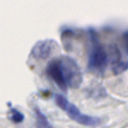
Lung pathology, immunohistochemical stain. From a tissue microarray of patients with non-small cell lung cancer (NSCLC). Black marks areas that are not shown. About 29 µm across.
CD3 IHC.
The field consists mainly of alveoli.